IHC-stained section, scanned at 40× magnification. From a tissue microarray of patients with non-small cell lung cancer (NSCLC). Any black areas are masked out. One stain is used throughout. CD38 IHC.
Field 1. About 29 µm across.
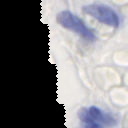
Tissue: alveoli
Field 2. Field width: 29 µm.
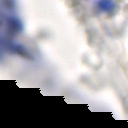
Tissue: alveoli